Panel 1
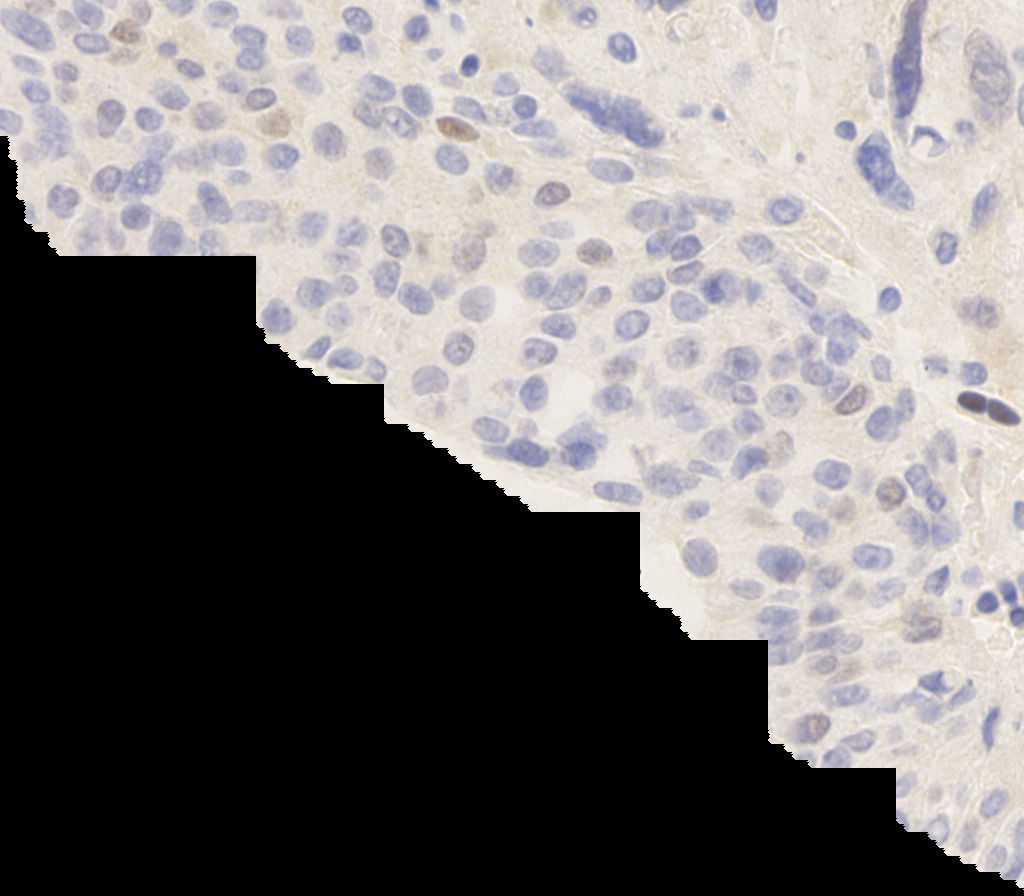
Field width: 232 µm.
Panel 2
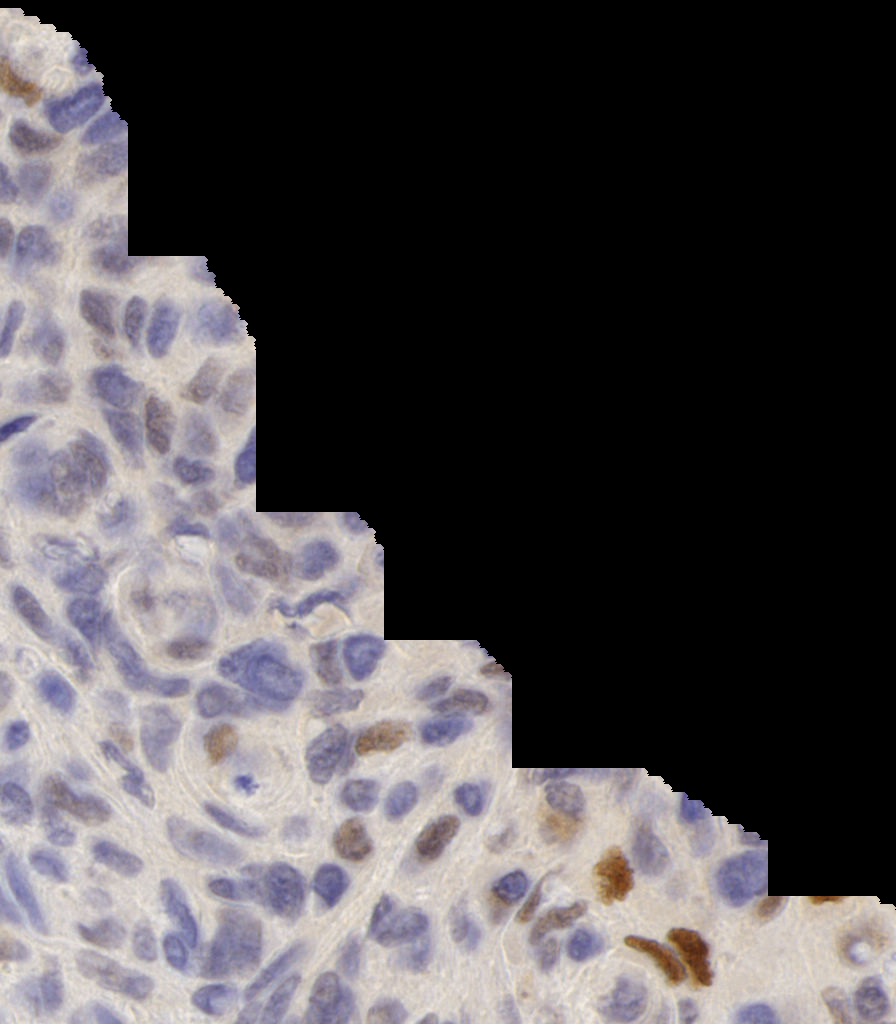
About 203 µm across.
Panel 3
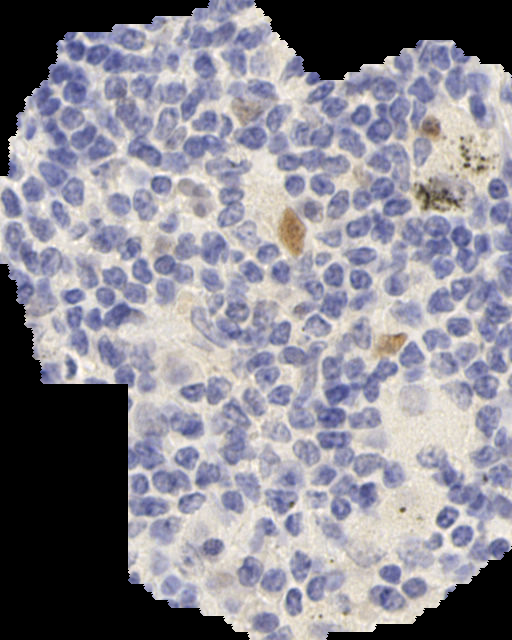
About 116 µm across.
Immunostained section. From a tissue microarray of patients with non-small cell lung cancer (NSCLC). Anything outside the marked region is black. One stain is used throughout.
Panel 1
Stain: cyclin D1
Tissue: tumor
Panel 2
Tissue: tumor
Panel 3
Tissue: immune cells